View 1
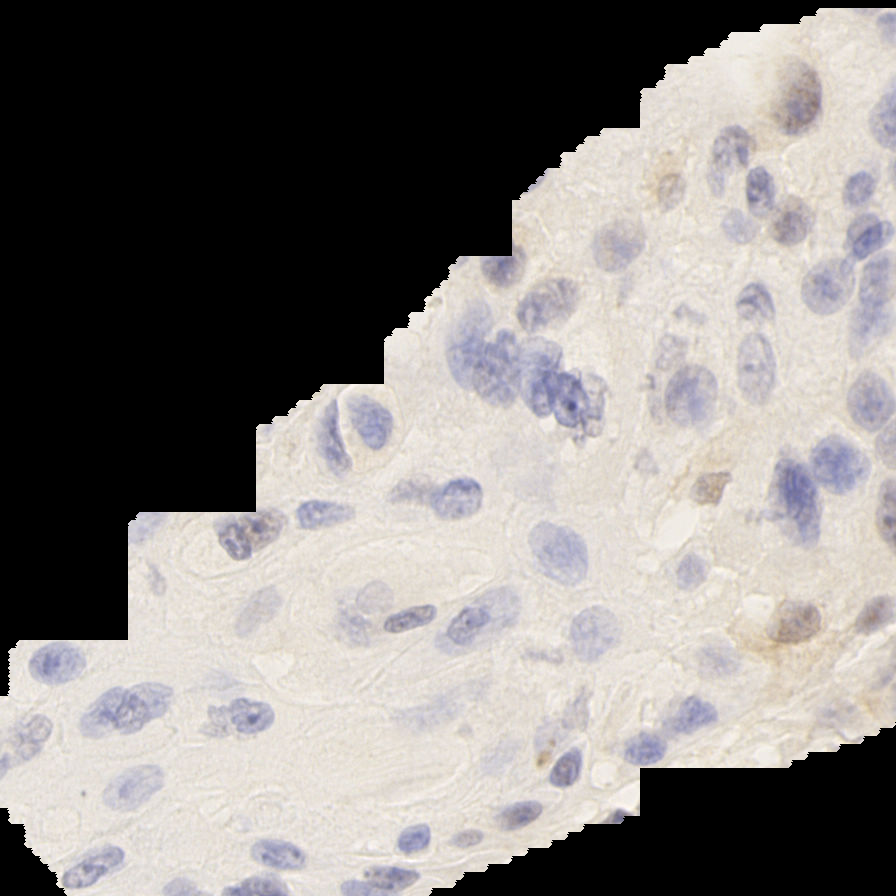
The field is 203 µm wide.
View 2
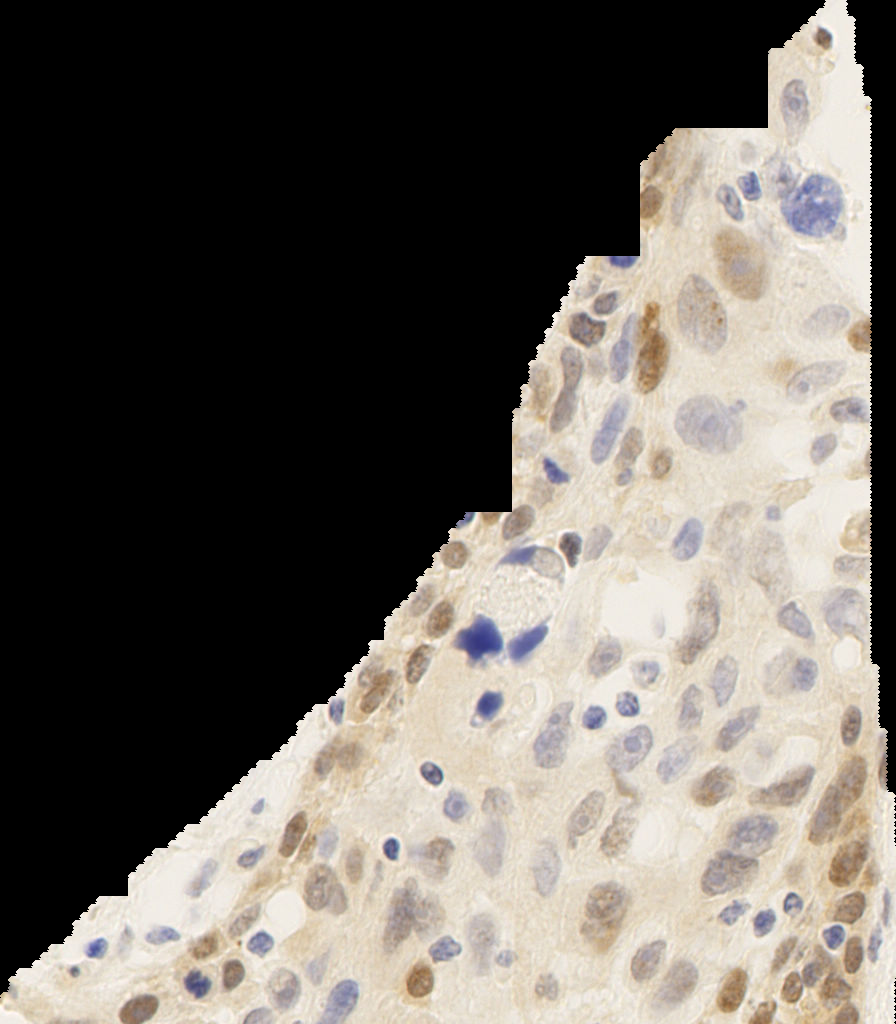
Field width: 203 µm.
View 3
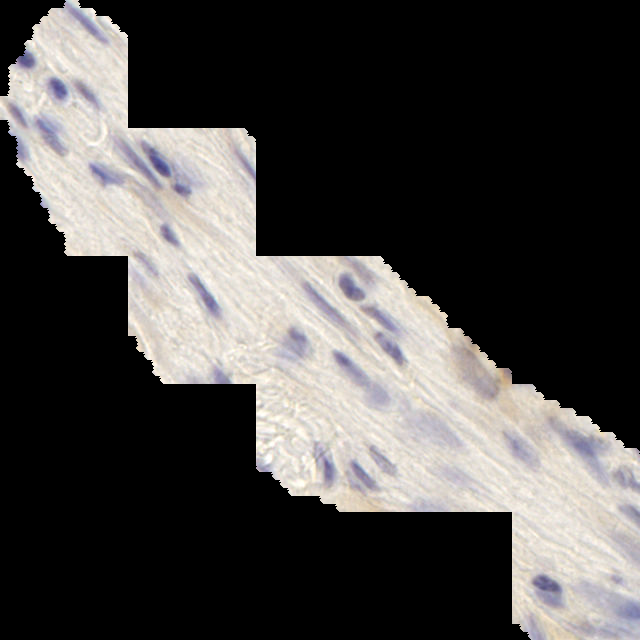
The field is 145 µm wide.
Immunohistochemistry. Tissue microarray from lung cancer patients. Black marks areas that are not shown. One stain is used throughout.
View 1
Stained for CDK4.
Tissue type: tumor cells.
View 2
Tumor cells.
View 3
The field consists mainly of stromal tissue.